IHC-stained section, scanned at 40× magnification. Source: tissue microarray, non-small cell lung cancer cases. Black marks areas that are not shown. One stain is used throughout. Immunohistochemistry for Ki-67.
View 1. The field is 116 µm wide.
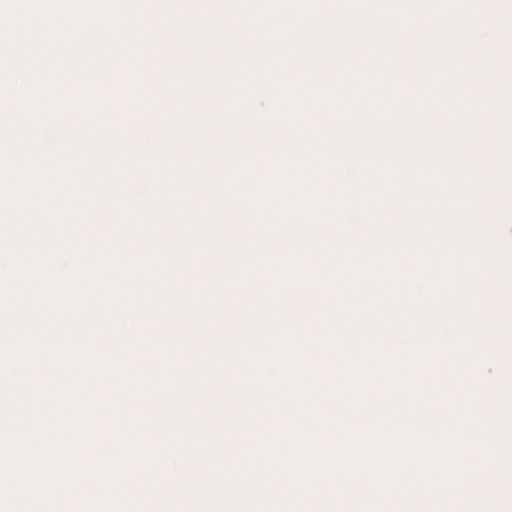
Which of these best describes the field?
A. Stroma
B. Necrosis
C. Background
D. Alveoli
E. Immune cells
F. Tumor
C. Background
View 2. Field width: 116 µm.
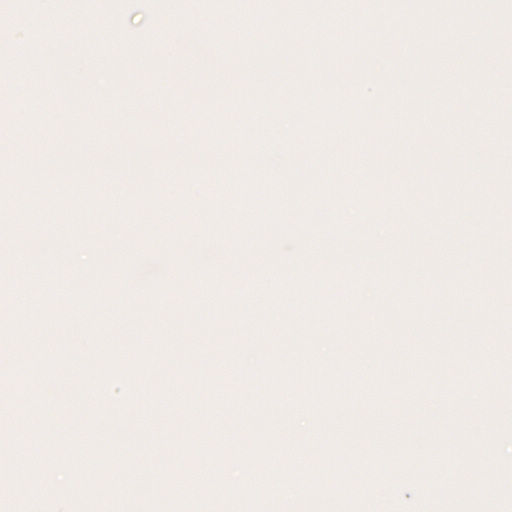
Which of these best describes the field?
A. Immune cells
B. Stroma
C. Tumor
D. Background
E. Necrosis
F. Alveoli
D. Background